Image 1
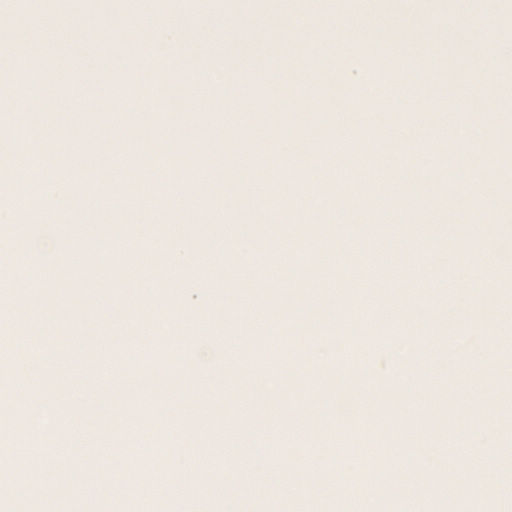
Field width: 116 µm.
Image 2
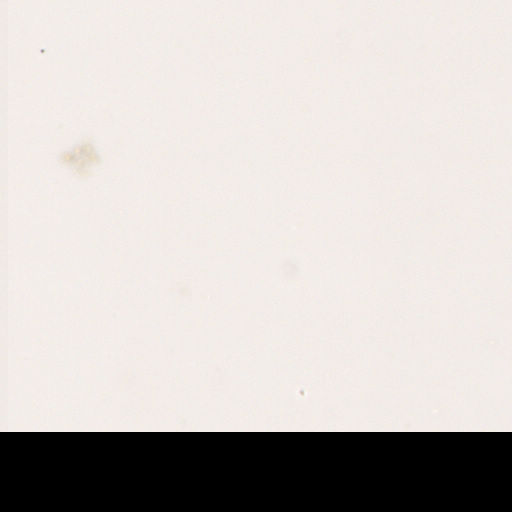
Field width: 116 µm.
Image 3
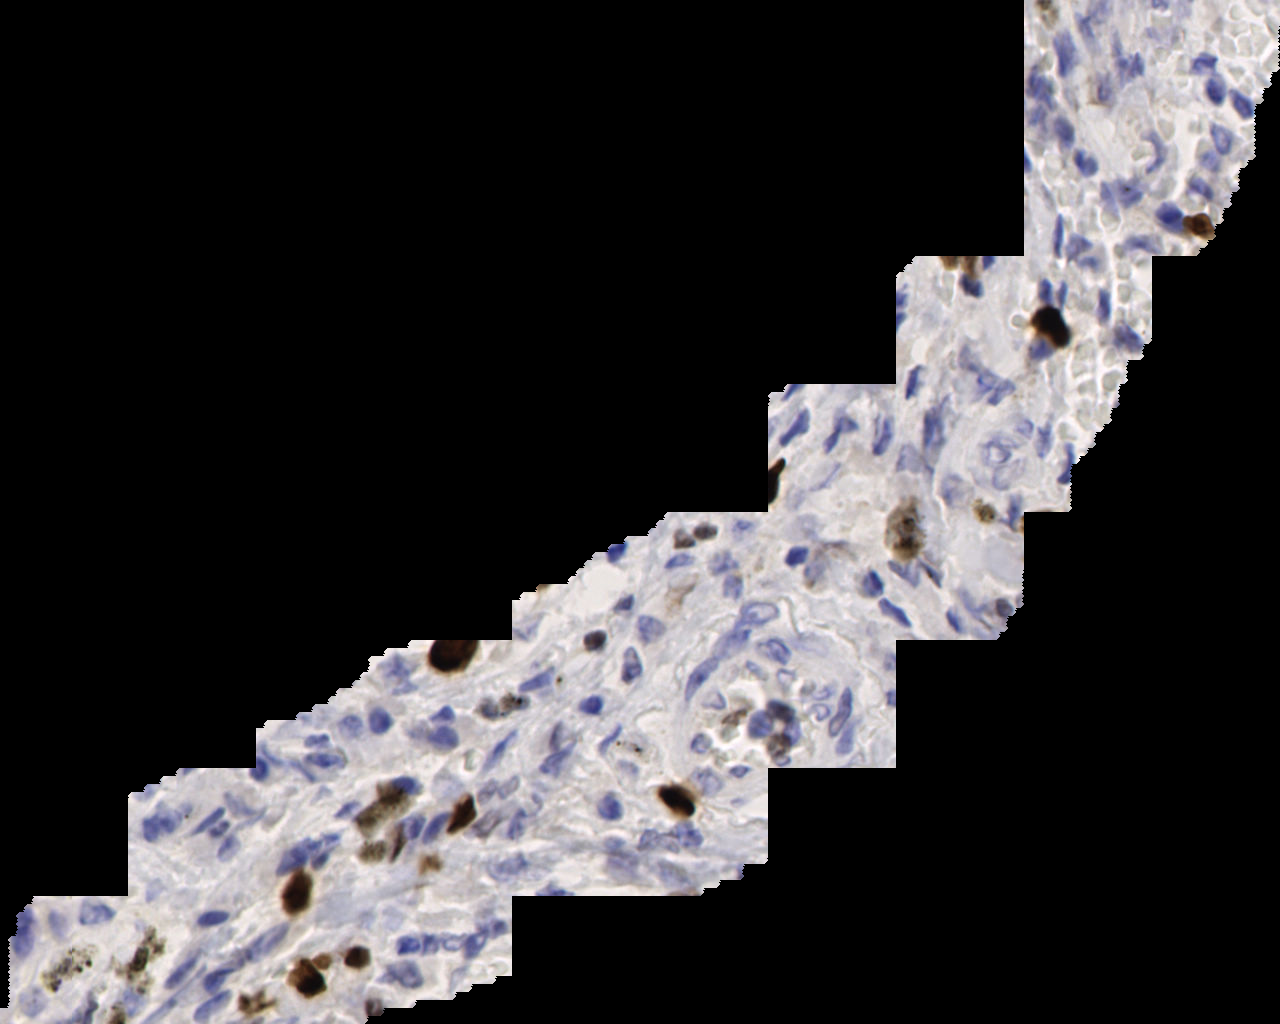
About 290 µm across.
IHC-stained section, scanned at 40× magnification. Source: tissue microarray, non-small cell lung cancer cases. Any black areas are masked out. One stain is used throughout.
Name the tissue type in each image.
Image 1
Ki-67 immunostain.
Background.
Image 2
Background.
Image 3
Stromal tissue.